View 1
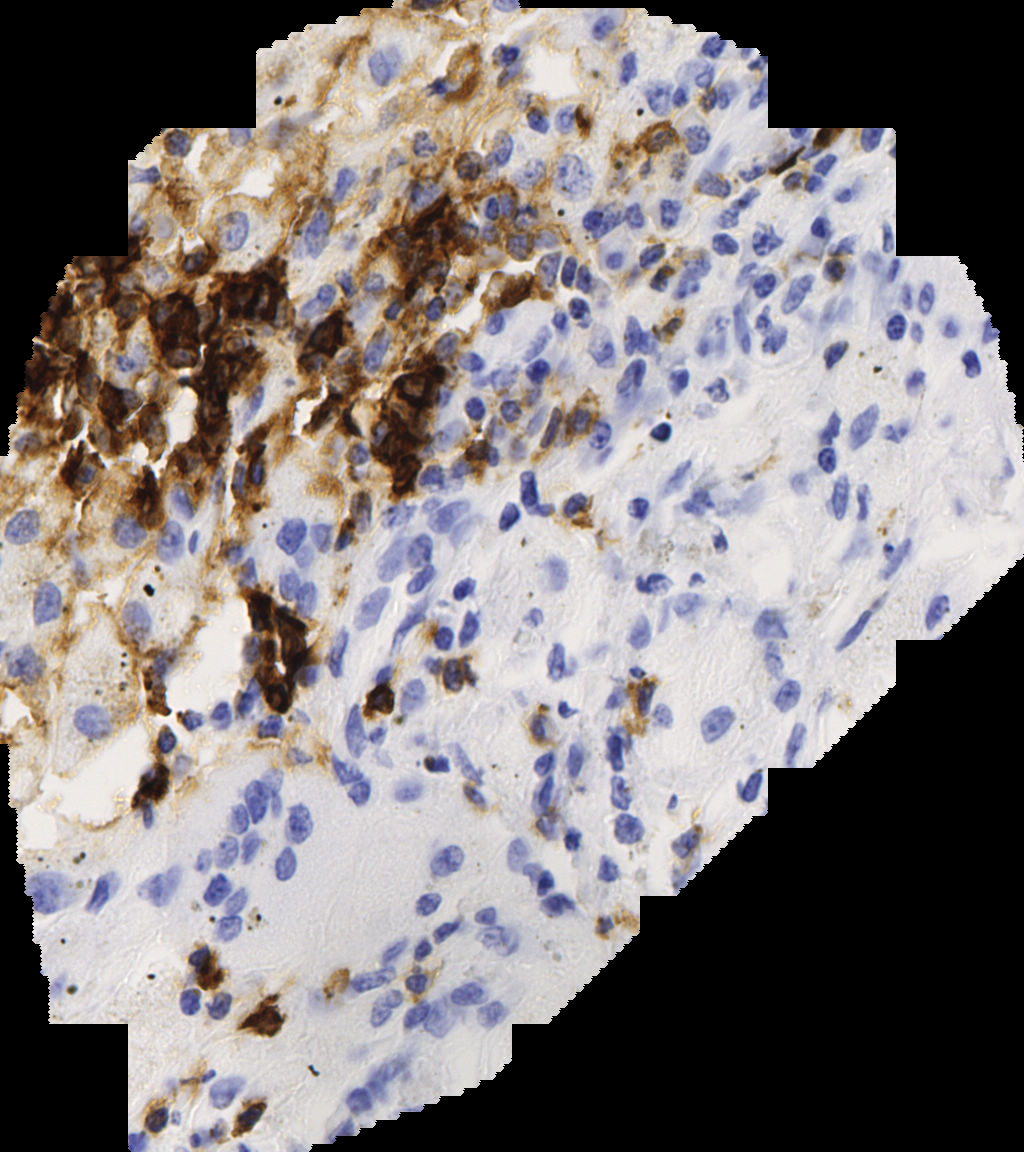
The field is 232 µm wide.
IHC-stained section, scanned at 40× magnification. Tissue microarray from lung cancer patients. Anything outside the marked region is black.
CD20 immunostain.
This field shows immune cells.
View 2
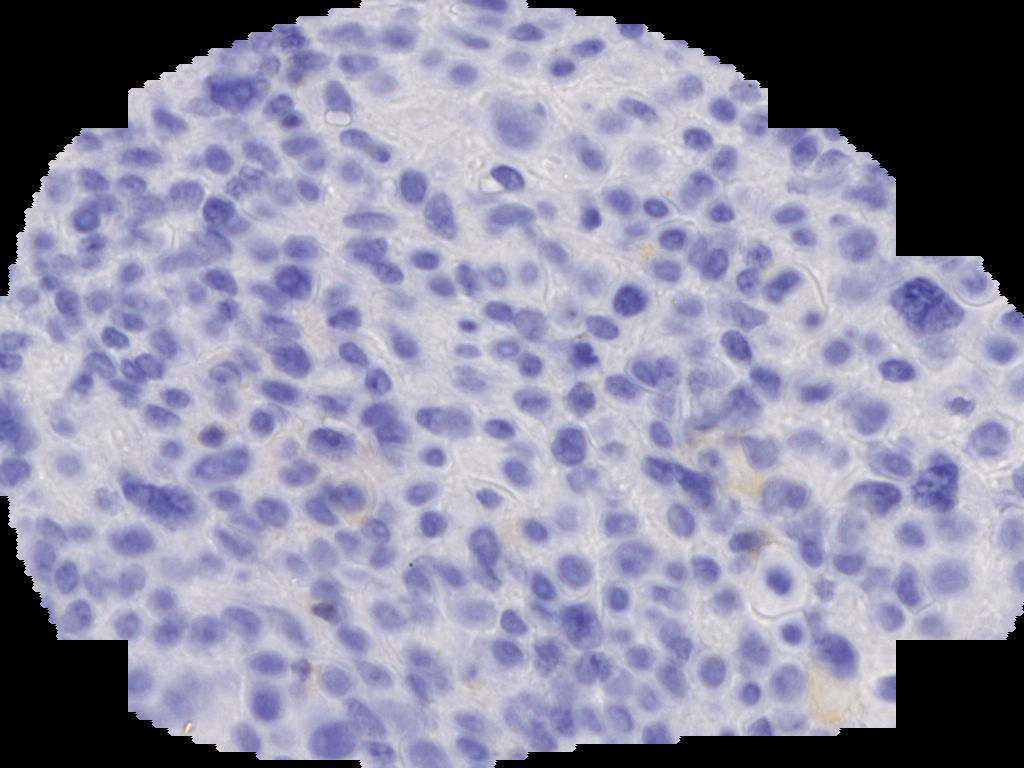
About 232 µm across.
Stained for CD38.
This field shows tumor tissue.
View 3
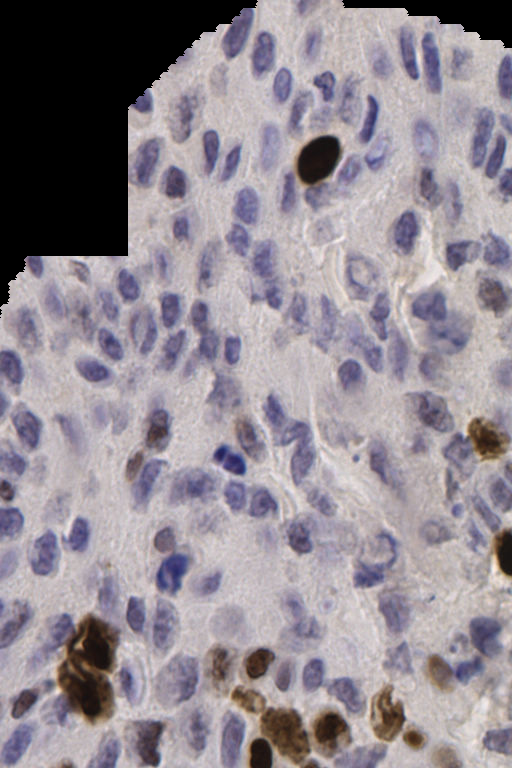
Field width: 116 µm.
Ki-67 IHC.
Tumor tissue.
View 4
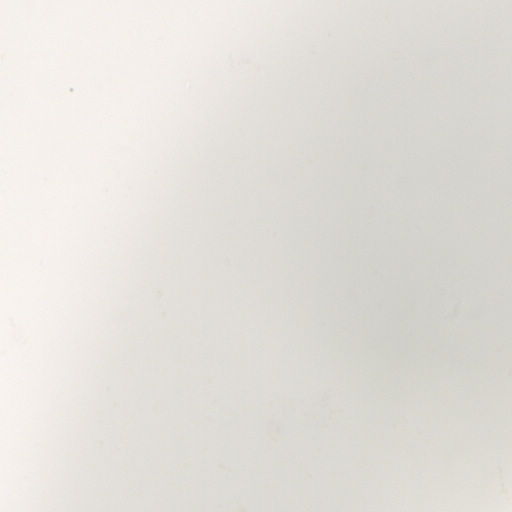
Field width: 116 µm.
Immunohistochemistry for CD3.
Labeled "background".